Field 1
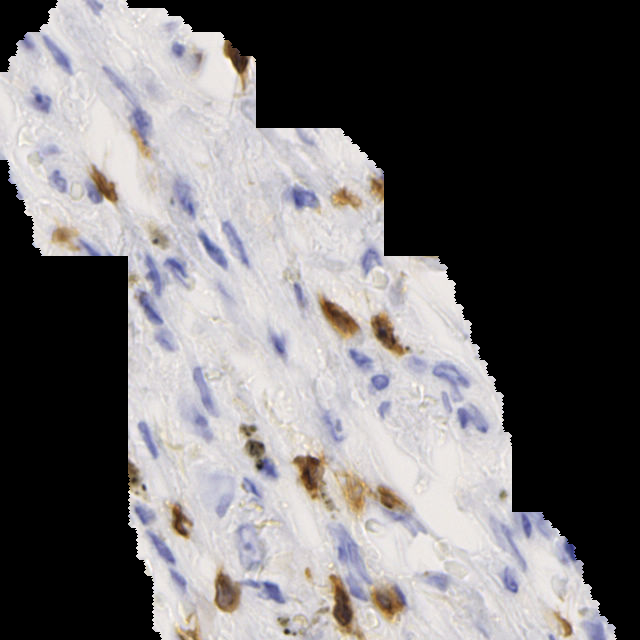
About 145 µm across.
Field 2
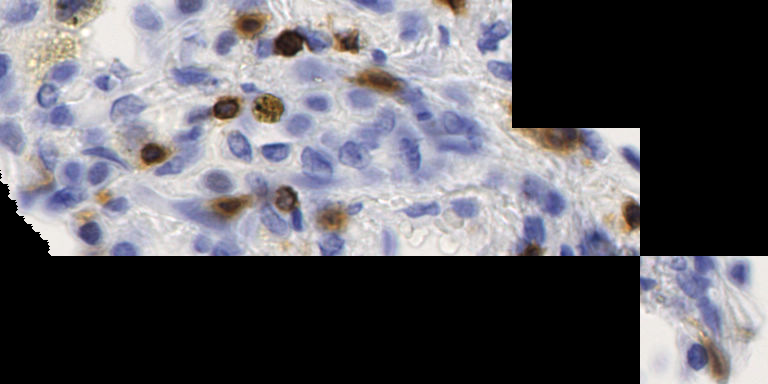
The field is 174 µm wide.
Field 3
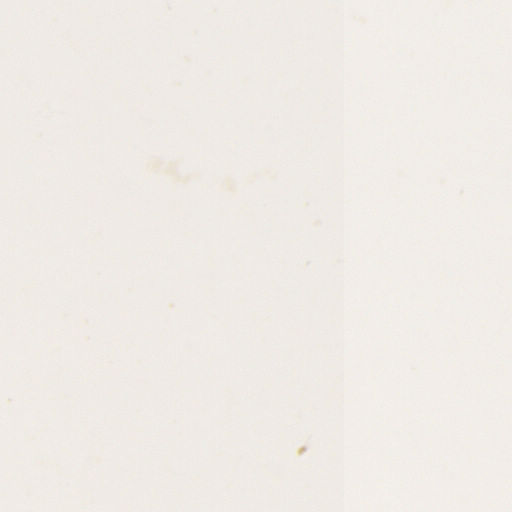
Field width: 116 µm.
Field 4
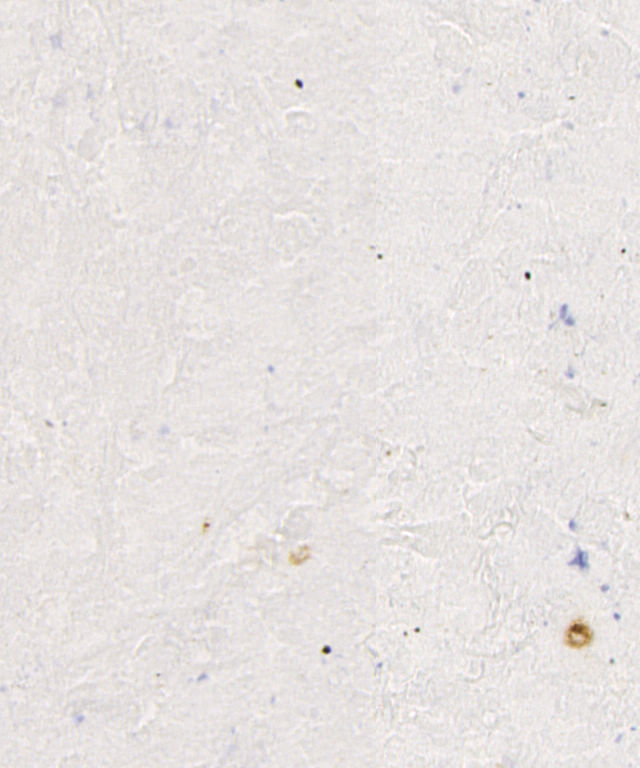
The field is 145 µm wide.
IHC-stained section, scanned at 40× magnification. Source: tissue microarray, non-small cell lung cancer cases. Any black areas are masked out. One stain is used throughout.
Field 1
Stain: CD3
Tissue: stroma
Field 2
Tissue: alveoli
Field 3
Tissue: background
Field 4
Tissue: necrosis